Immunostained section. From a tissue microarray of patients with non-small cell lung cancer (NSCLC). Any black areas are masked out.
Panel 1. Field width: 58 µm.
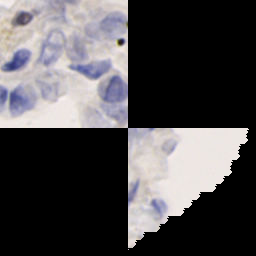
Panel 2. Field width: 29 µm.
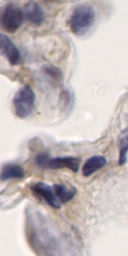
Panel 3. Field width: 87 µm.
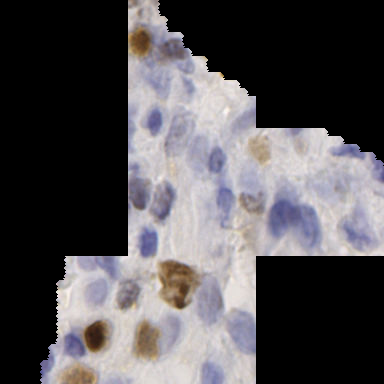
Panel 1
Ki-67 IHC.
This field shows alveoli.
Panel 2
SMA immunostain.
The region was marked as alveoli.
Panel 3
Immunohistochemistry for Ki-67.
The field consists mainly of stromal tissue.